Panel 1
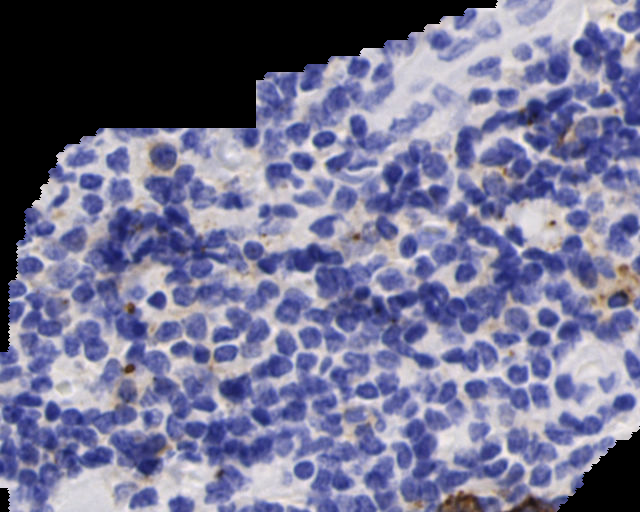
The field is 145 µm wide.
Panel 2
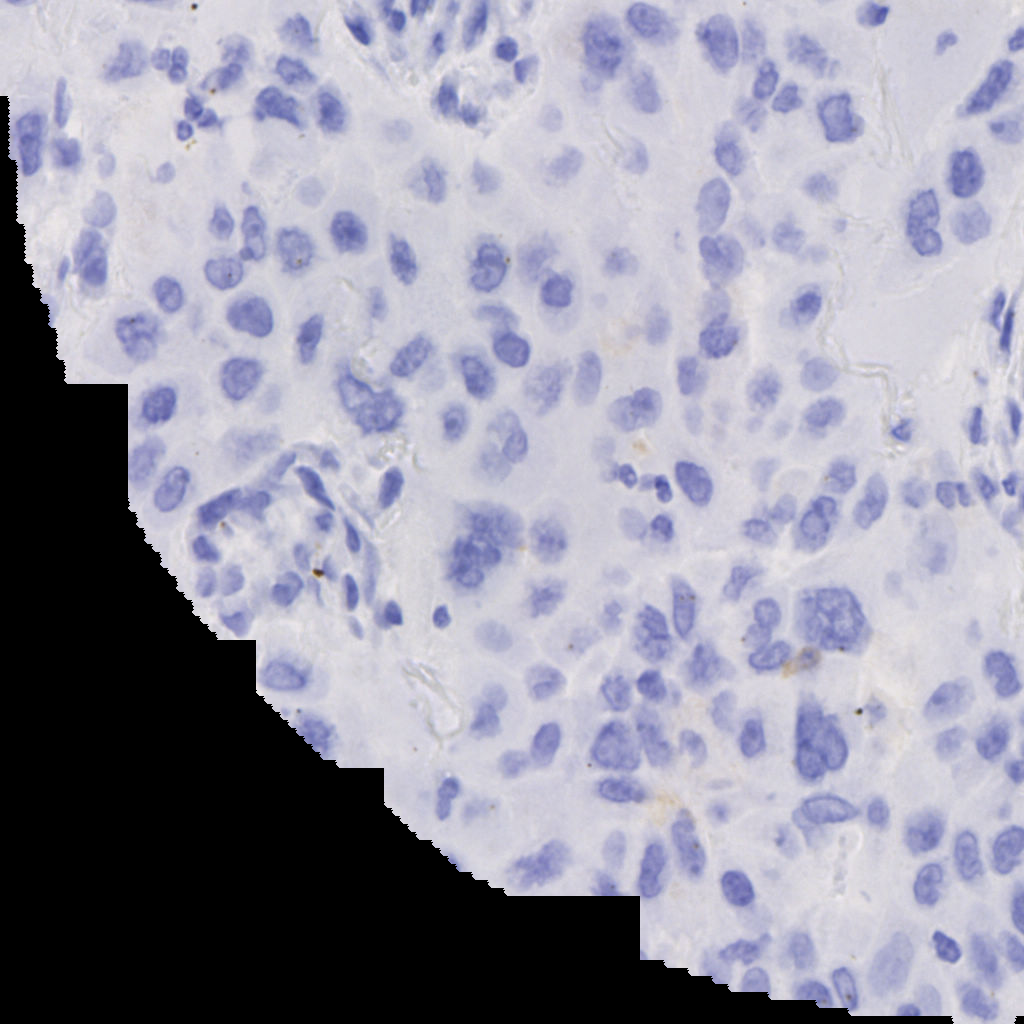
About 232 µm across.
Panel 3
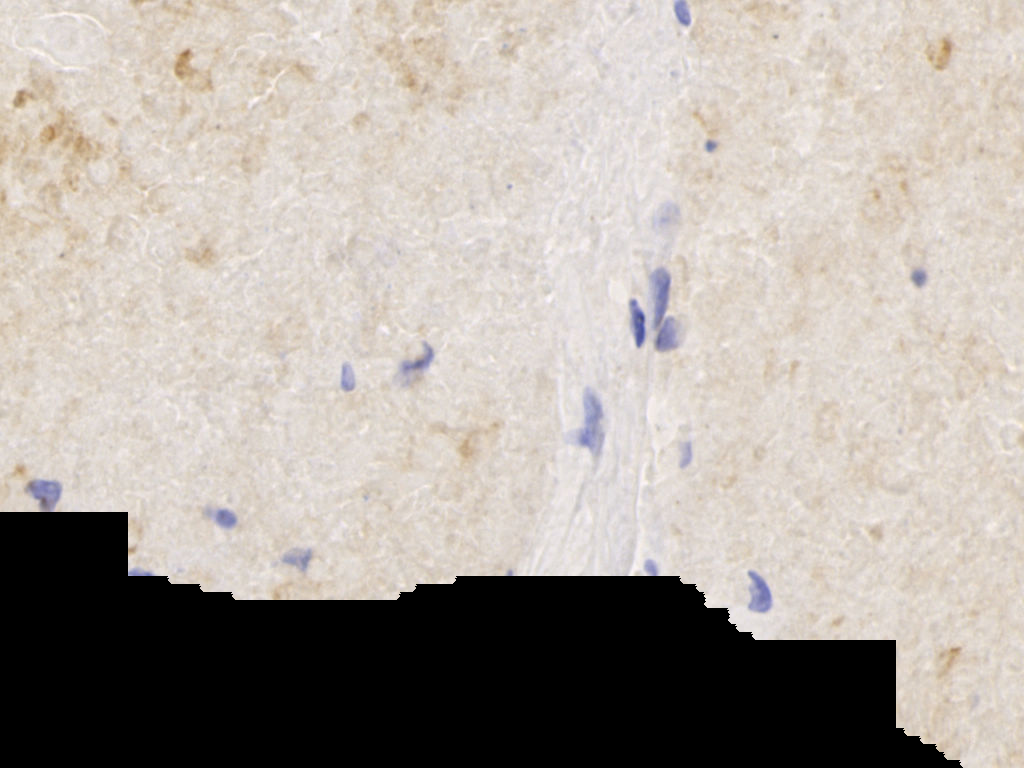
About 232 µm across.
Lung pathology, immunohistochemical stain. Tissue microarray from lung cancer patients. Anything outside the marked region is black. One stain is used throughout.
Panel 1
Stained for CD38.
Tissue type: immune cells.
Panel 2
The field consists mainly of tumor.
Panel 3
Necrosis.